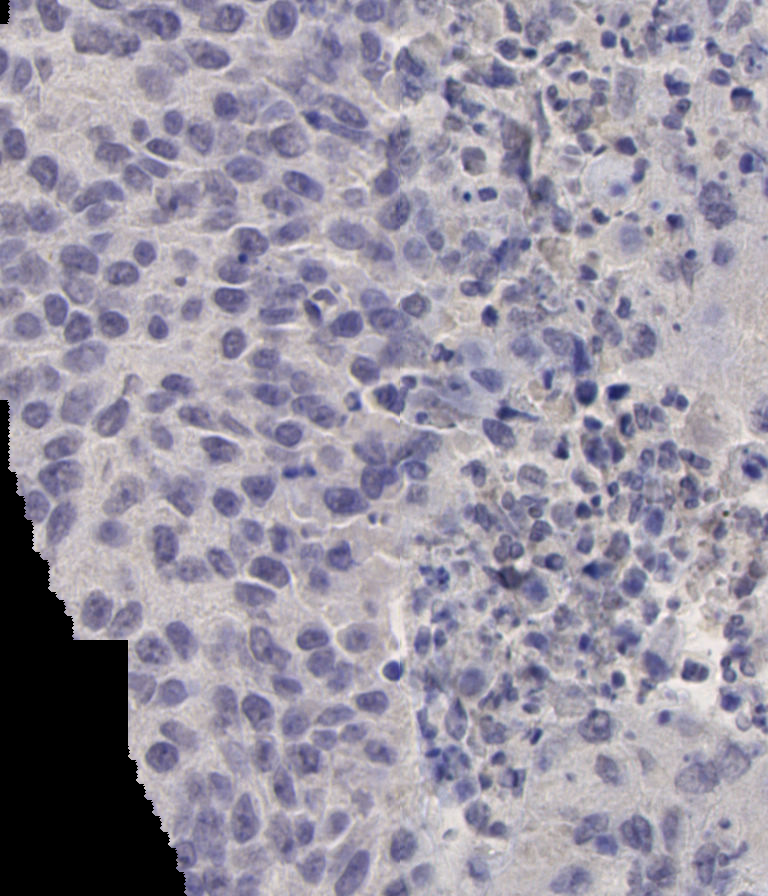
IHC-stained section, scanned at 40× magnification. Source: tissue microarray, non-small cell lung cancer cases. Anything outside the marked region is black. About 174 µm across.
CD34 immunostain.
The region was marked as tumor tissue.